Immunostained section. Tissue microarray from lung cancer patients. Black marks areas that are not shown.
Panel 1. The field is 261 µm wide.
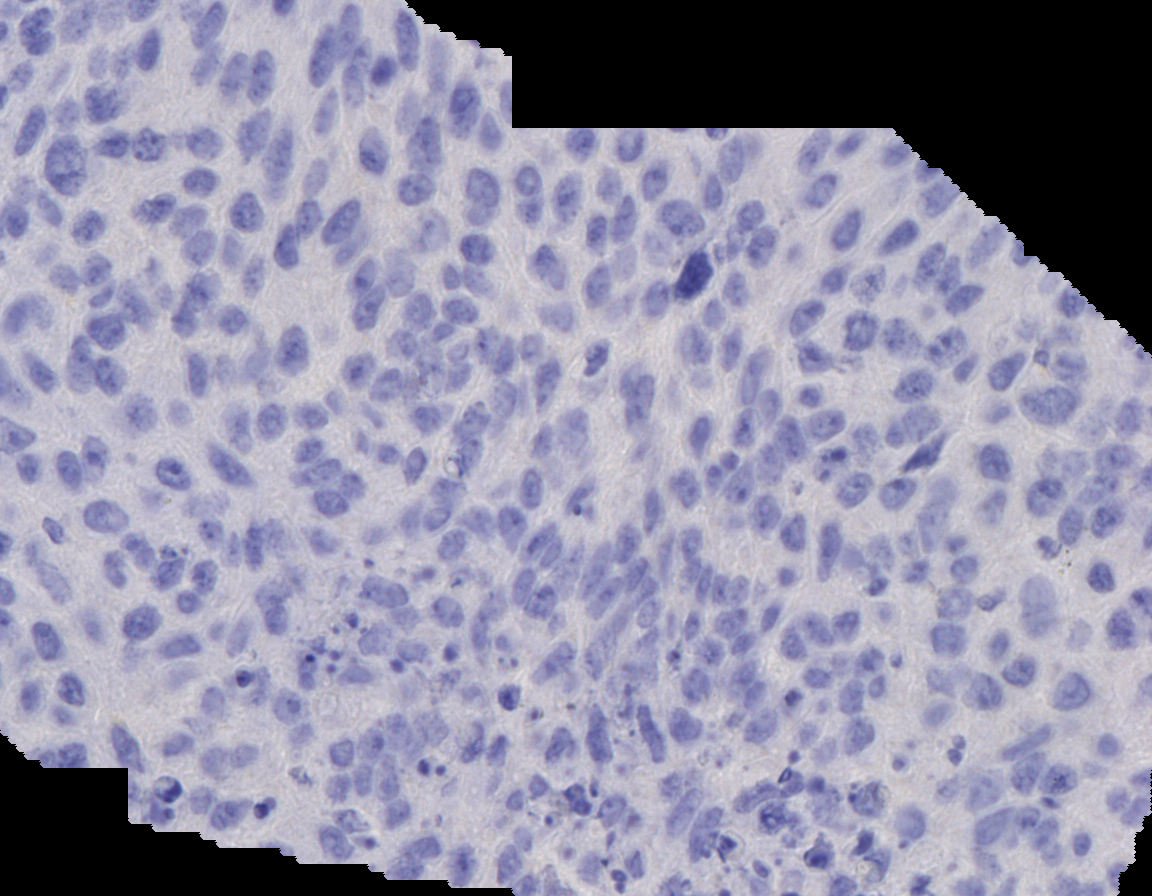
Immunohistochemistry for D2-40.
The field consists mainly of tumor.
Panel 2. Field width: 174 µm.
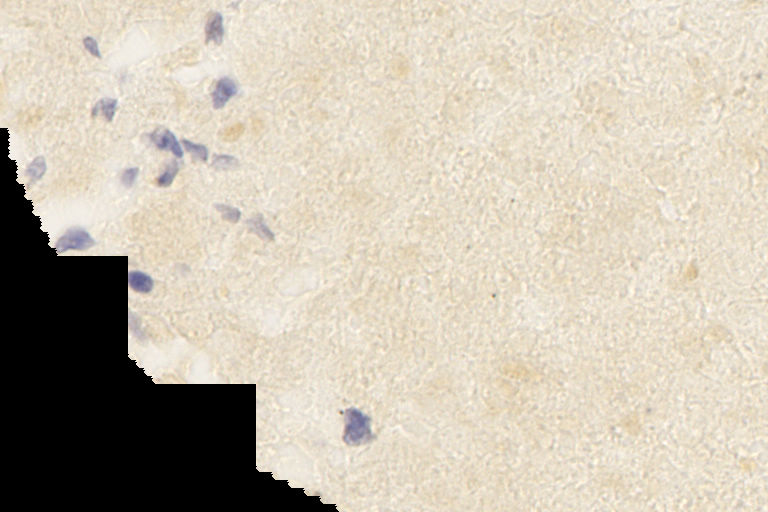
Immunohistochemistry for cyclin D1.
This field shows necrosis.
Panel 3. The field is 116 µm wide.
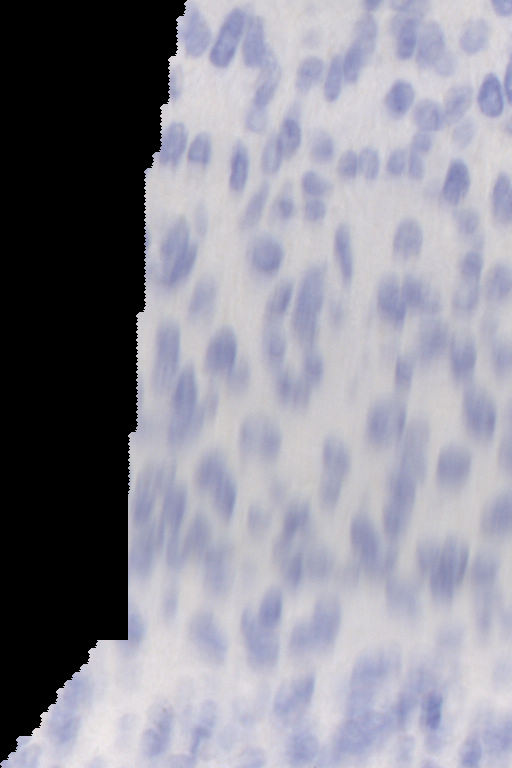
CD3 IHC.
Tumor.
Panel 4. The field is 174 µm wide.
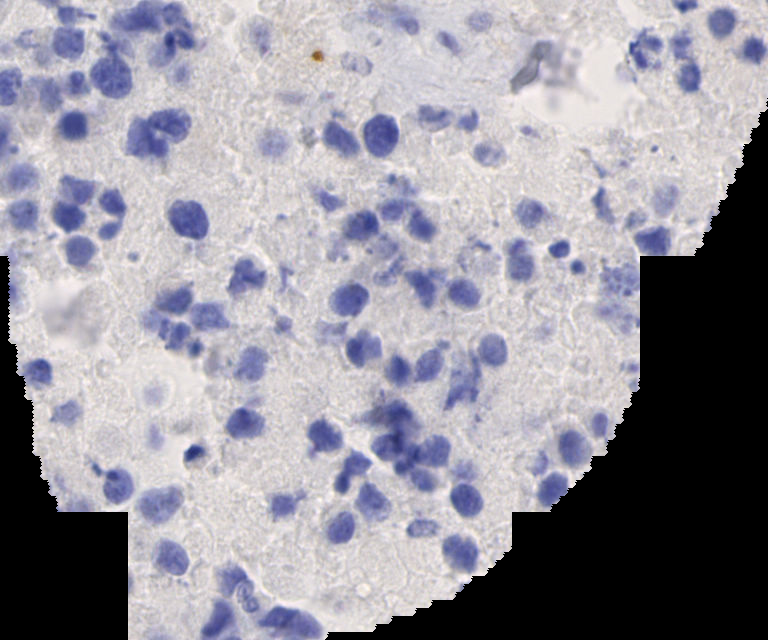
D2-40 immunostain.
Necrosis.